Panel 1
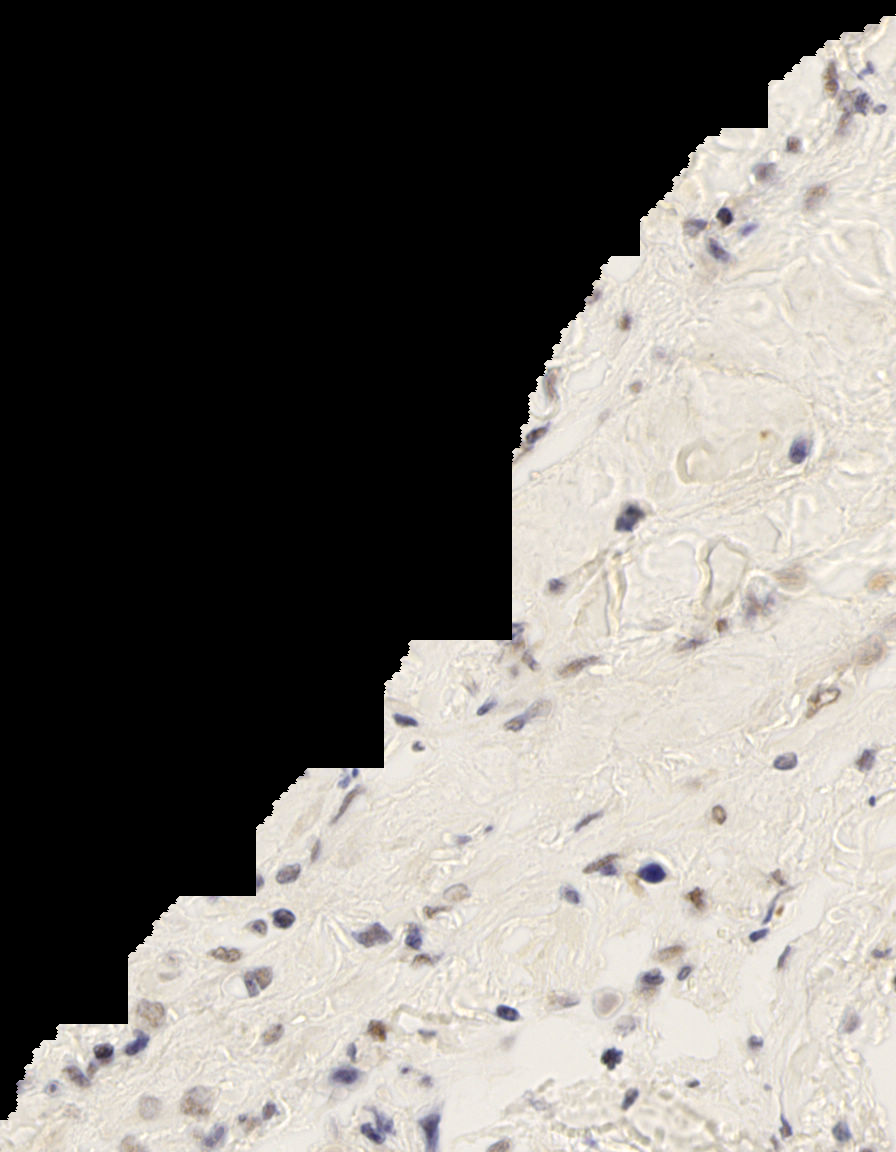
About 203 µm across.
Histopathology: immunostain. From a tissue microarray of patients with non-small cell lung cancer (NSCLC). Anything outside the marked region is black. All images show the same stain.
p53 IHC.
{"tissue": "stroma"}
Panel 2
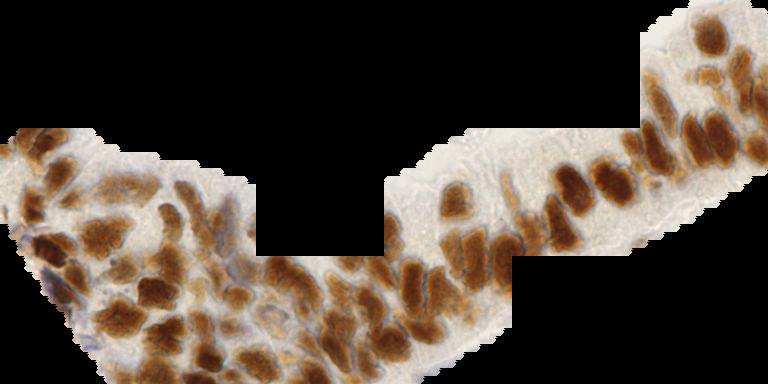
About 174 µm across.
{"tissue": "tumor"}
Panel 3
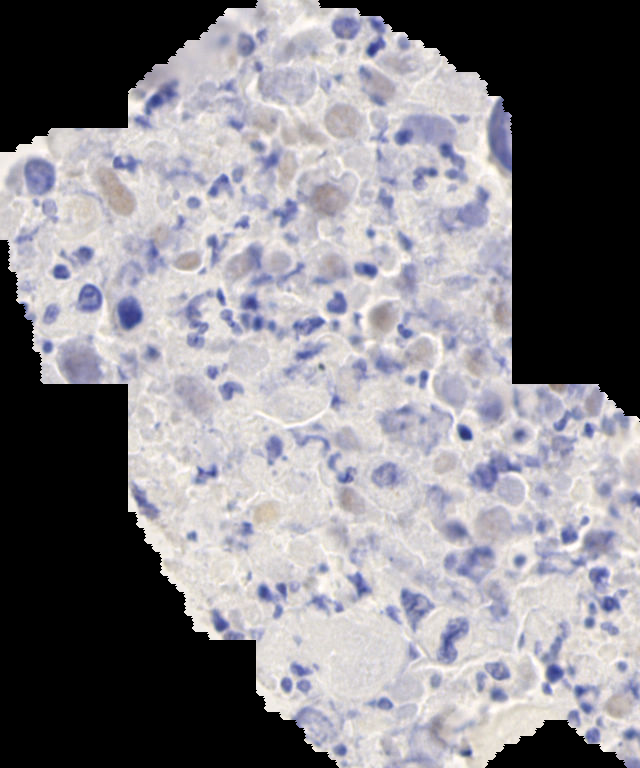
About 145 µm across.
{"tissue": "necrosis"}